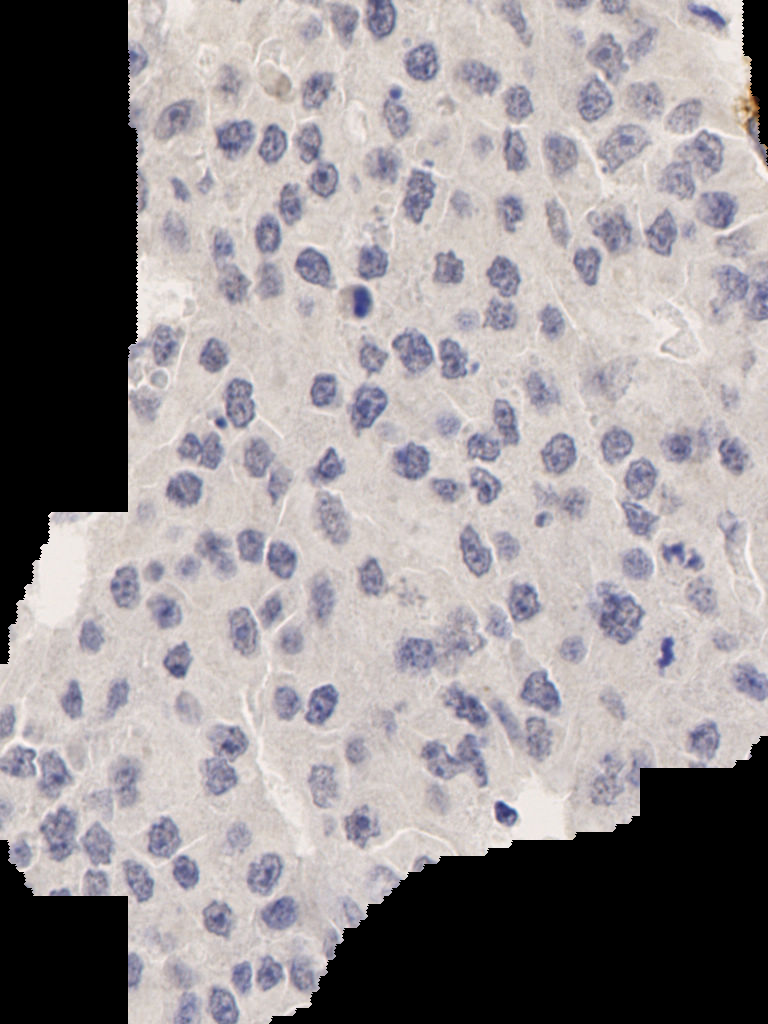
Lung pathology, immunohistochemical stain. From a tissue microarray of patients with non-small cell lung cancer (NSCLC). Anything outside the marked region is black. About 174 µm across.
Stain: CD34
Tissue: tumor